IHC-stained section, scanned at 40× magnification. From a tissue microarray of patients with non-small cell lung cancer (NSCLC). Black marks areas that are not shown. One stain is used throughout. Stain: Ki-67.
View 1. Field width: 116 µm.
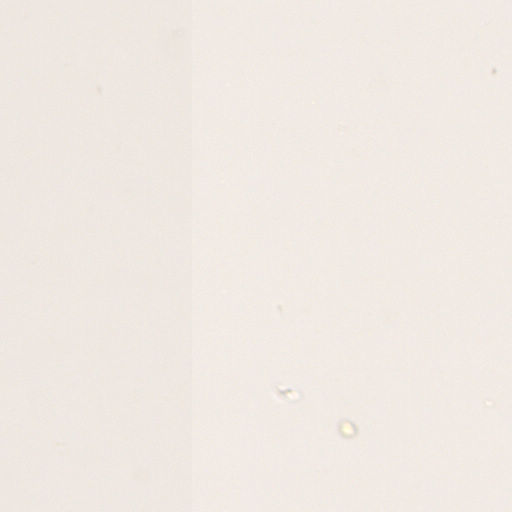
Tissue type: background.
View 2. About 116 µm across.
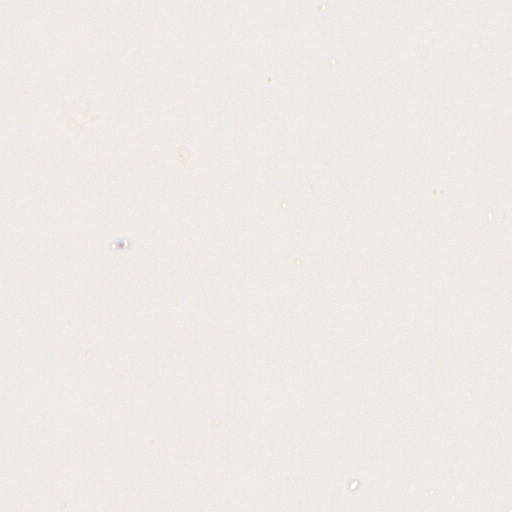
Background.
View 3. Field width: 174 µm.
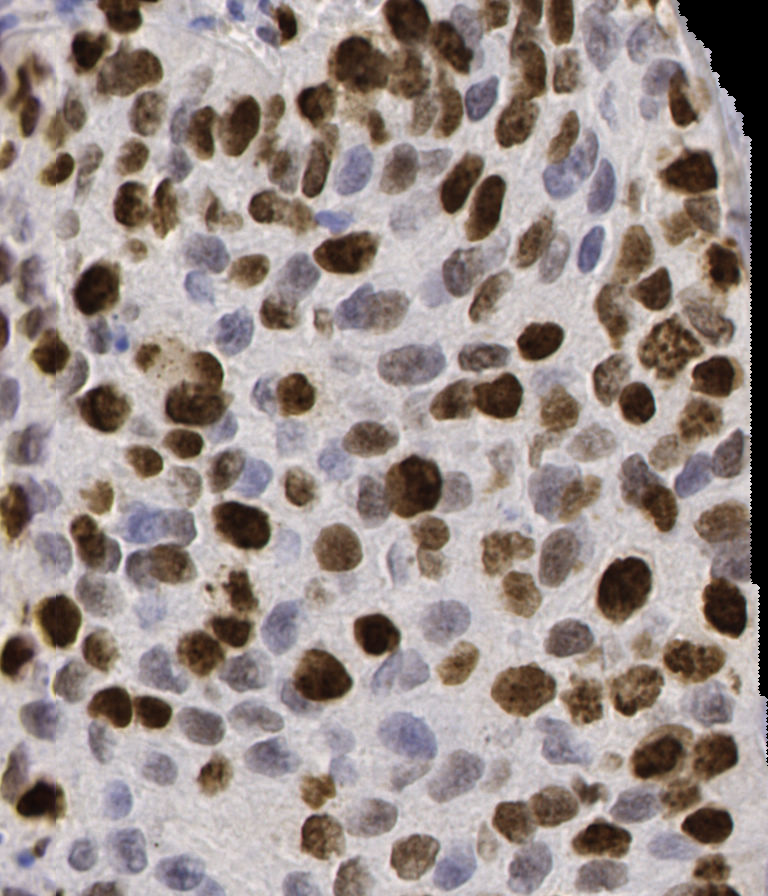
Tumor cells.
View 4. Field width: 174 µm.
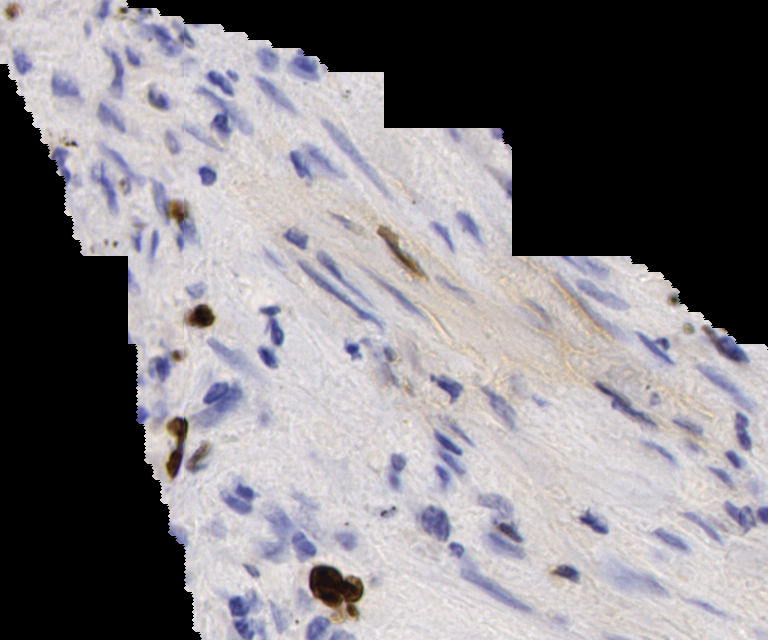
This field shows stromal tissue.